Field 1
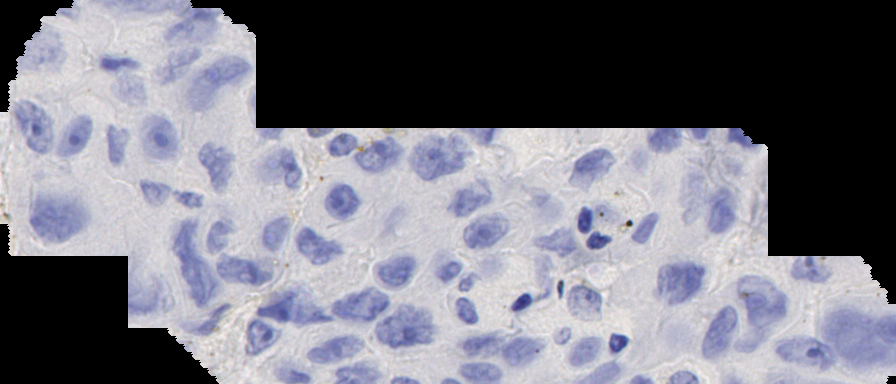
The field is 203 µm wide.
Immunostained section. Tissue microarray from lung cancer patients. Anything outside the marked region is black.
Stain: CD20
Tissue: tumor
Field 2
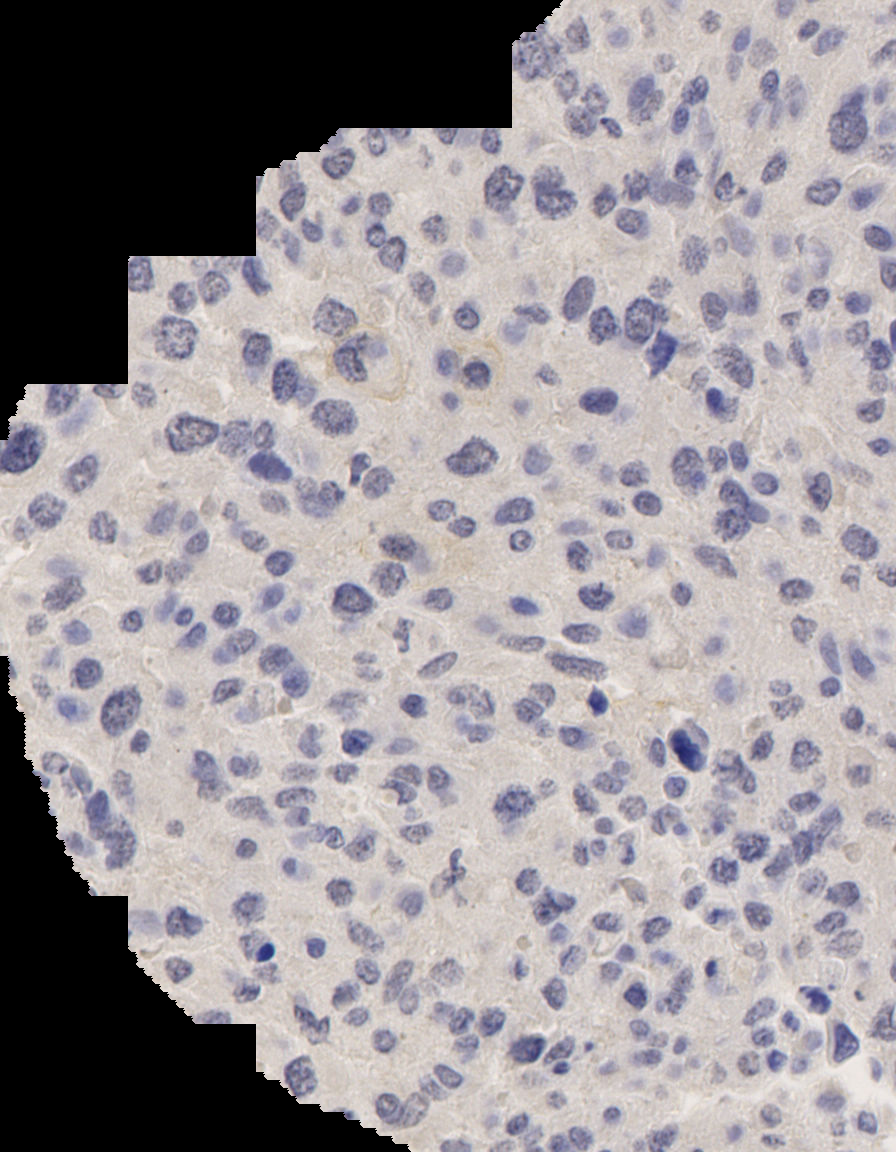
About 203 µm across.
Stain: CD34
Tissue: tumor
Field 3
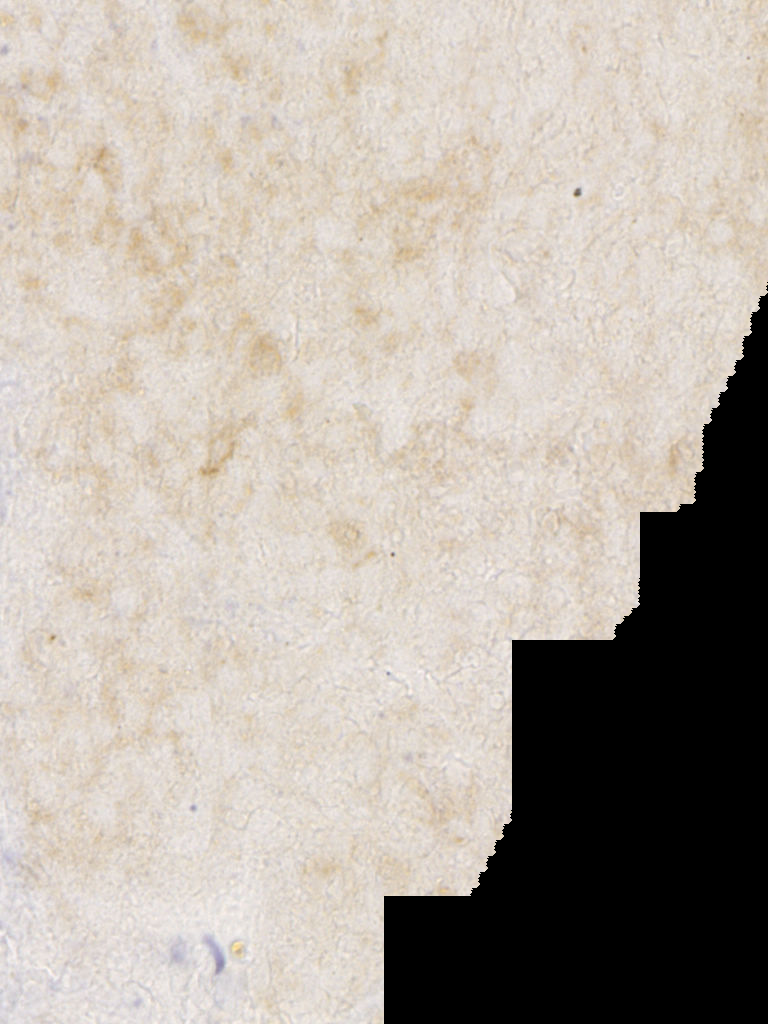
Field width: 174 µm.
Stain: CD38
Tissue: necrosis